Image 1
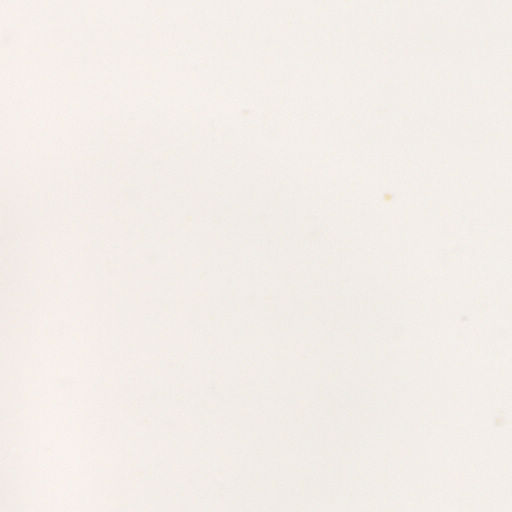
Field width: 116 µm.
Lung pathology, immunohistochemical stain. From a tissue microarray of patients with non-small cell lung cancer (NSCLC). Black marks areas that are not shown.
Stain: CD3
Tissue: background
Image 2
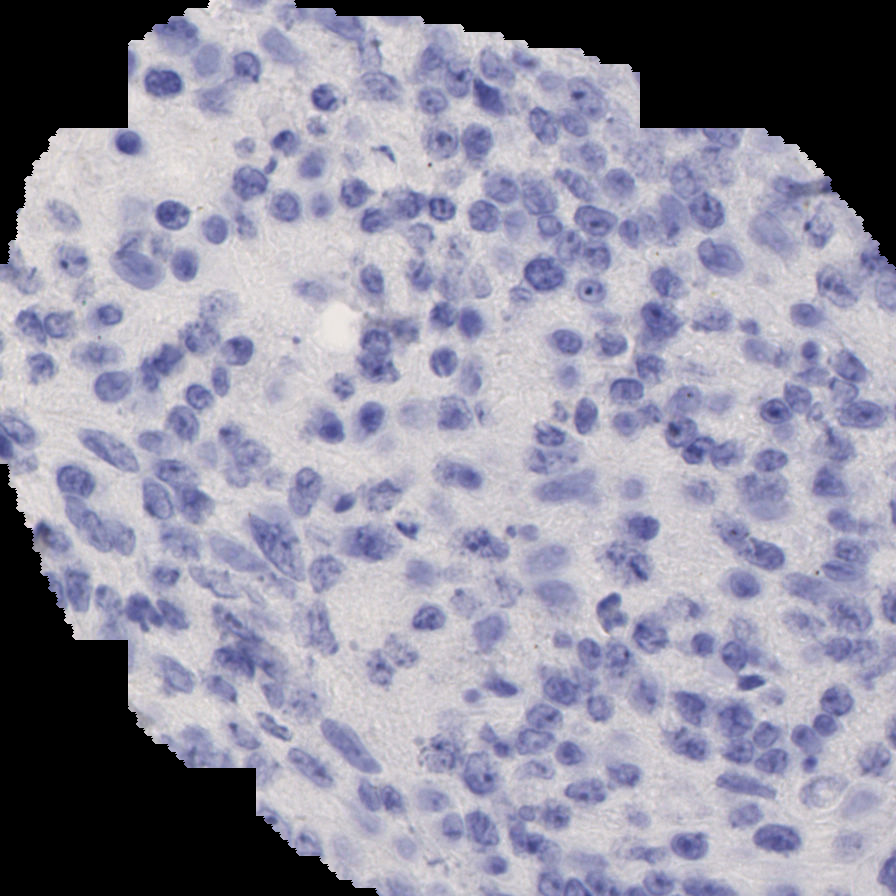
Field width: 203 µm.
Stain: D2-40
Tissue: tumor
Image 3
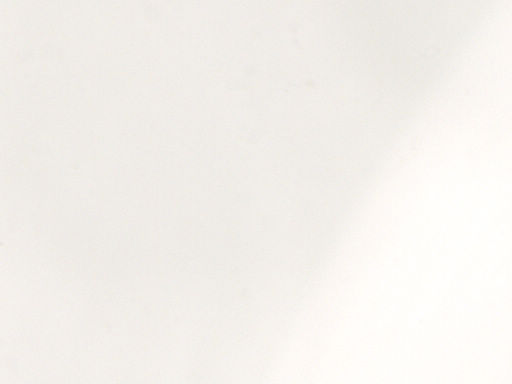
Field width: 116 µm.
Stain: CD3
Tissue: background
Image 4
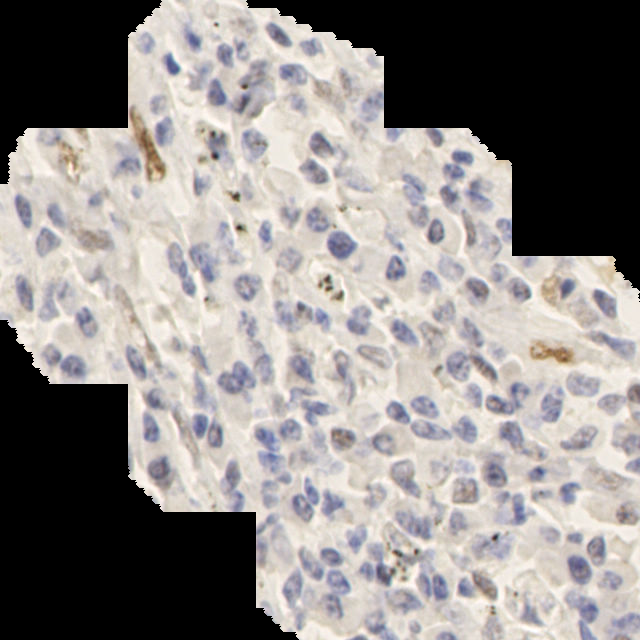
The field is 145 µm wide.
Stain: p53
Tissue: stroma